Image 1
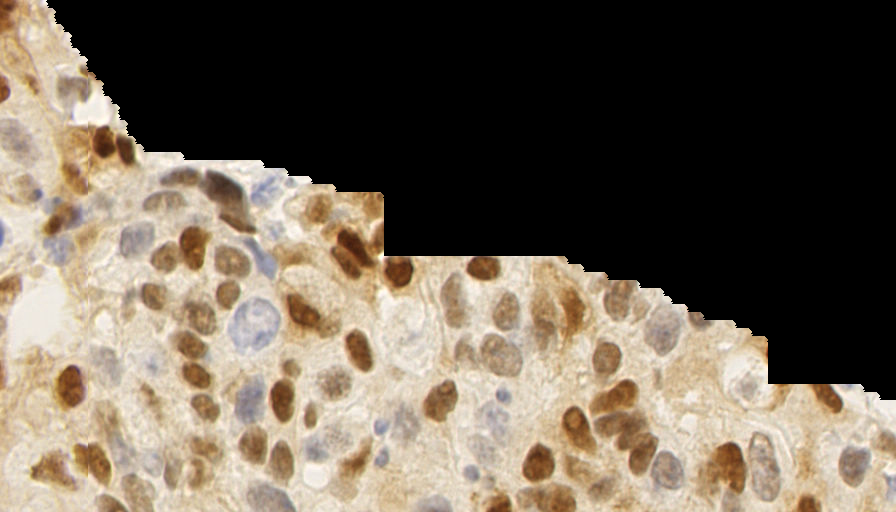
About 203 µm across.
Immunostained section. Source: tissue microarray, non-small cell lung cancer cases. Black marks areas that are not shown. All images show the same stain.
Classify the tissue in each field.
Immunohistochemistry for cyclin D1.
Tumor cells.
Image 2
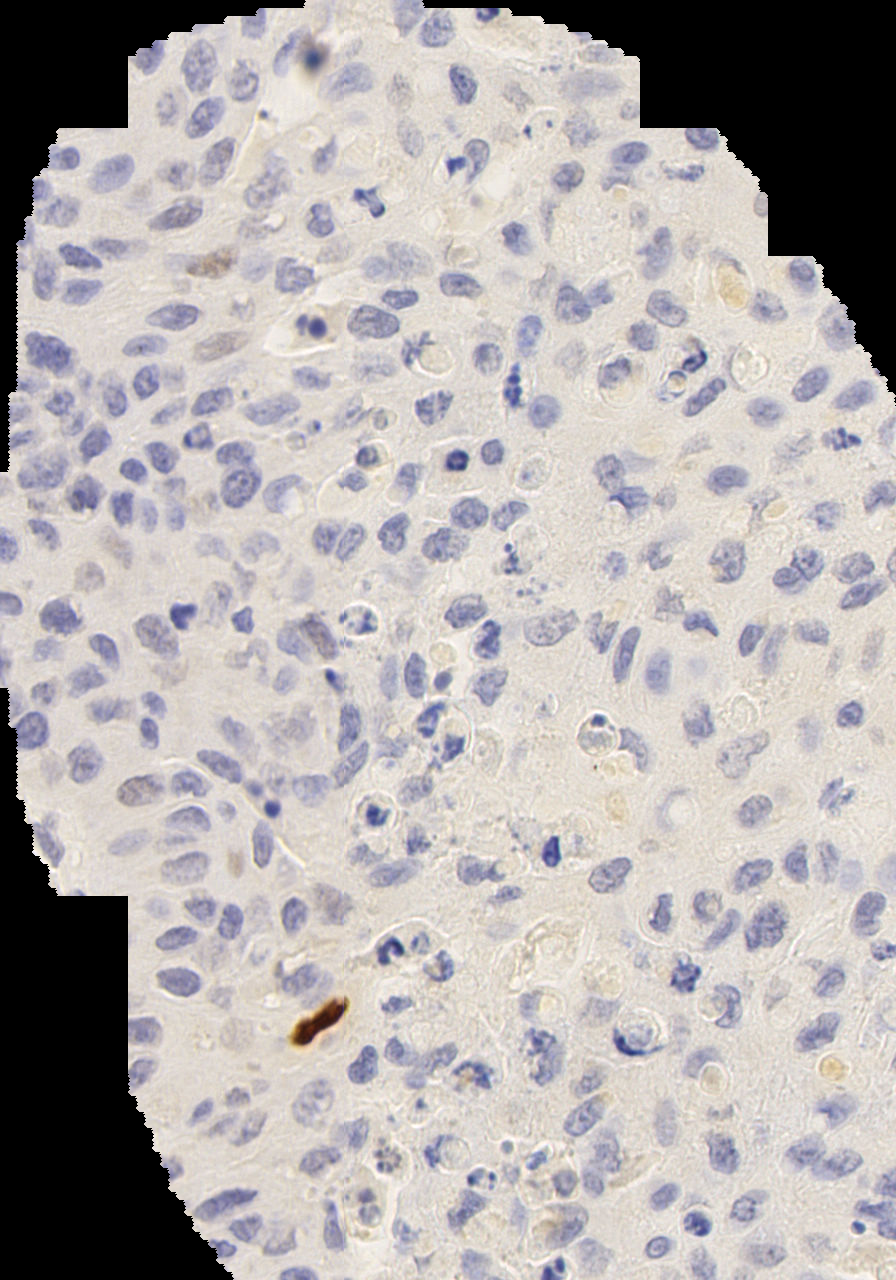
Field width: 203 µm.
Tumor cells.